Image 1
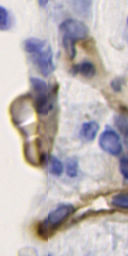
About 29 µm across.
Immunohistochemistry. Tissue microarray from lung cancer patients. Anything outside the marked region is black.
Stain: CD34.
{"tissue": "alveoli"}
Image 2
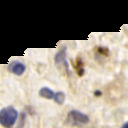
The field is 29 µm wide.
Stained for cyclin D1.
{"tissue": "alveoli"}